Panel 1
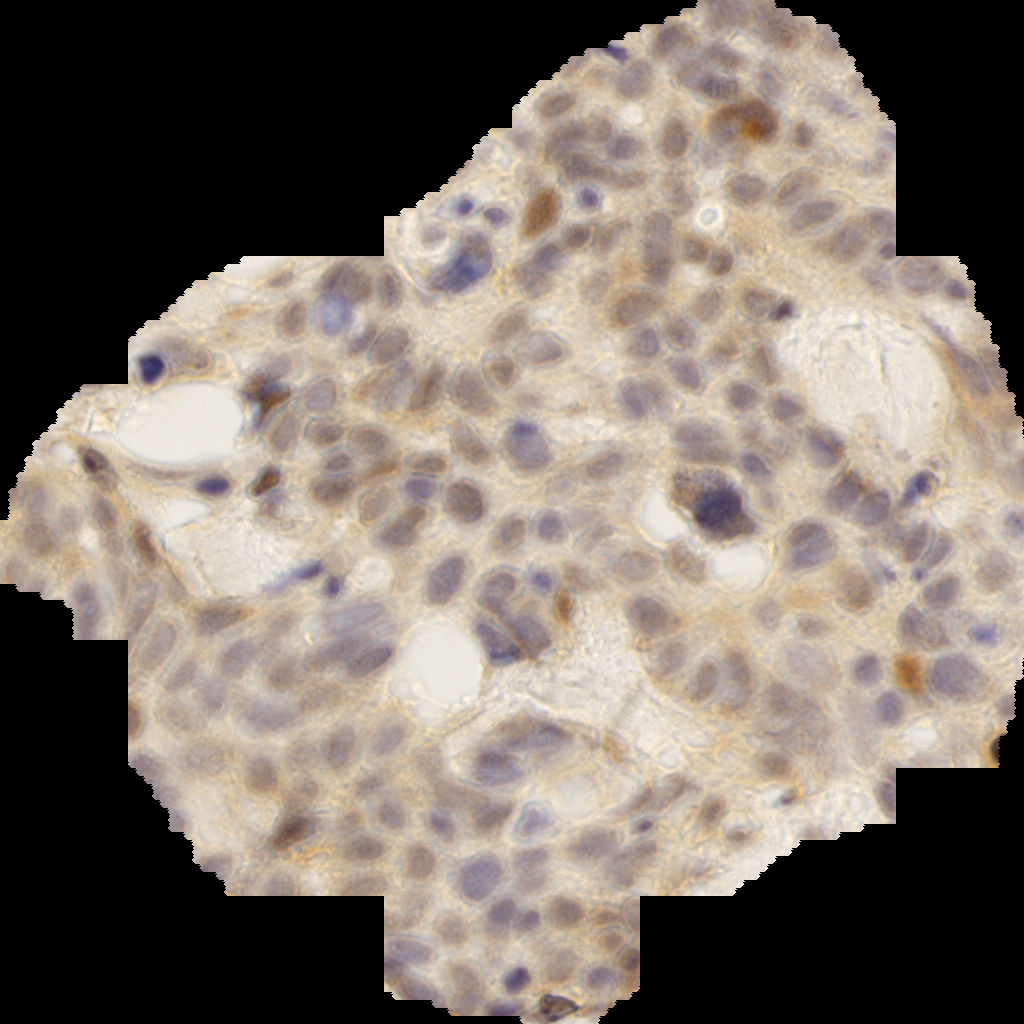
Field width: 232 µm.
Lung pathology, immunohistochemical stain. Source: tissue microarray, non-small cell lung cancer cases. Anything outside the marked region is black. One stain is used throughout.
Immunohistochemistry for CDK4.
Predominantly tumor tissue.
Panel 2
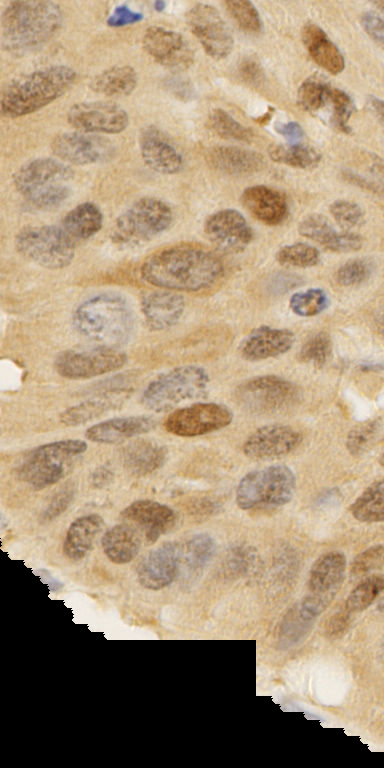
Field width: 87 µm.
Tissue type: tumor tissue.
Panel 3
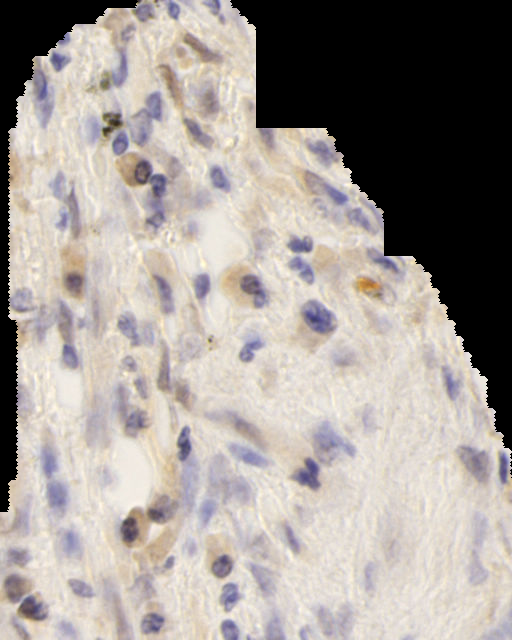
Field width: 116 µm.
The region was marked as stroma.
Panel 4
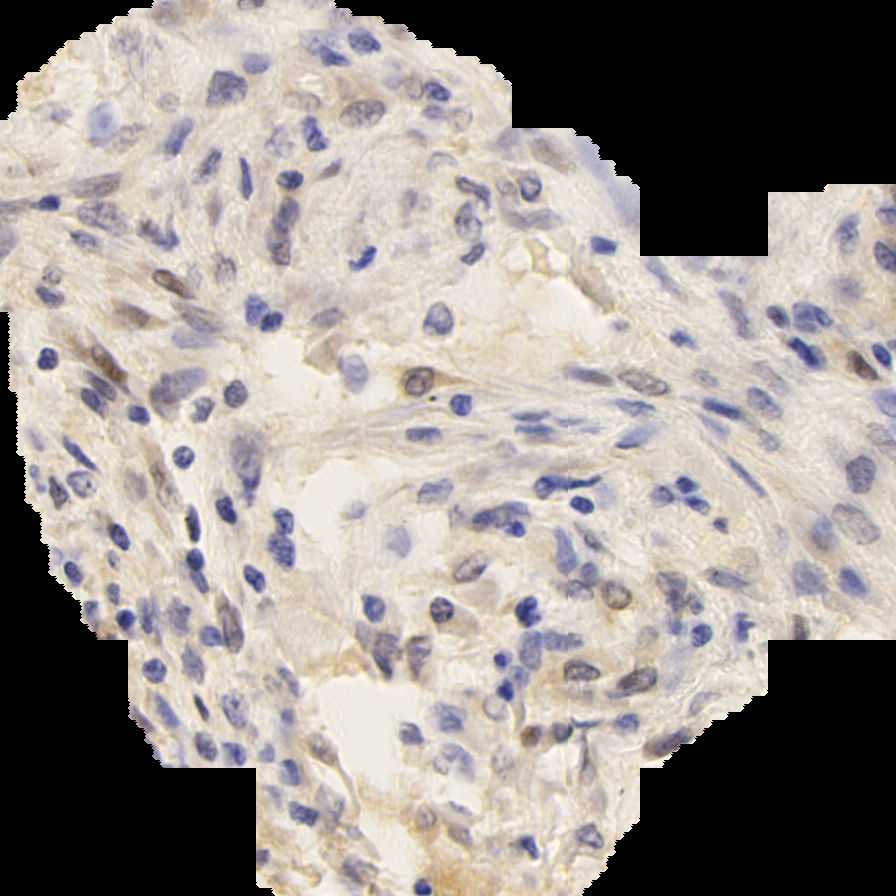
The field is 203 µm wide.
Predominantly stroma.